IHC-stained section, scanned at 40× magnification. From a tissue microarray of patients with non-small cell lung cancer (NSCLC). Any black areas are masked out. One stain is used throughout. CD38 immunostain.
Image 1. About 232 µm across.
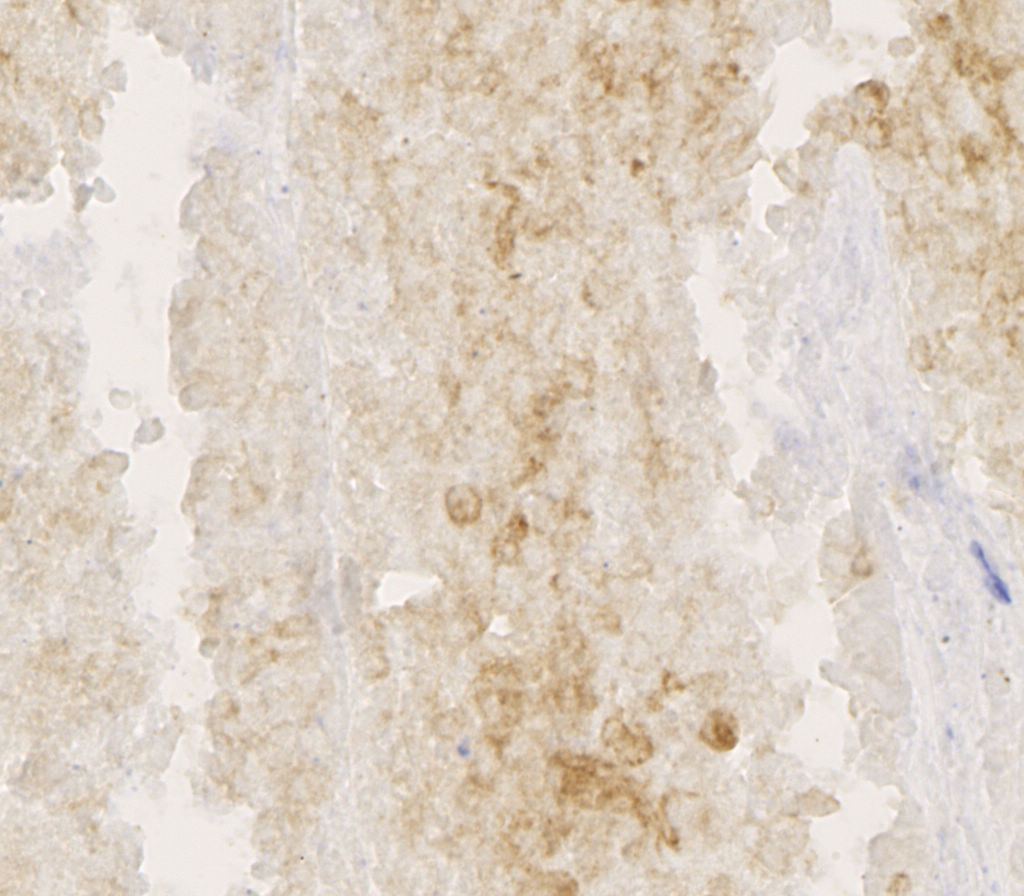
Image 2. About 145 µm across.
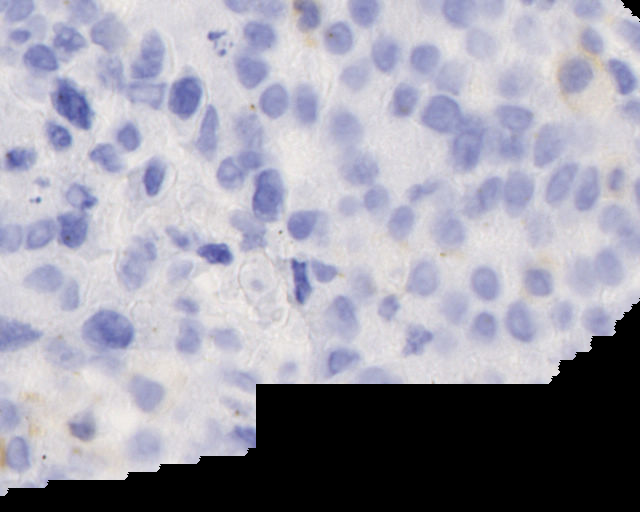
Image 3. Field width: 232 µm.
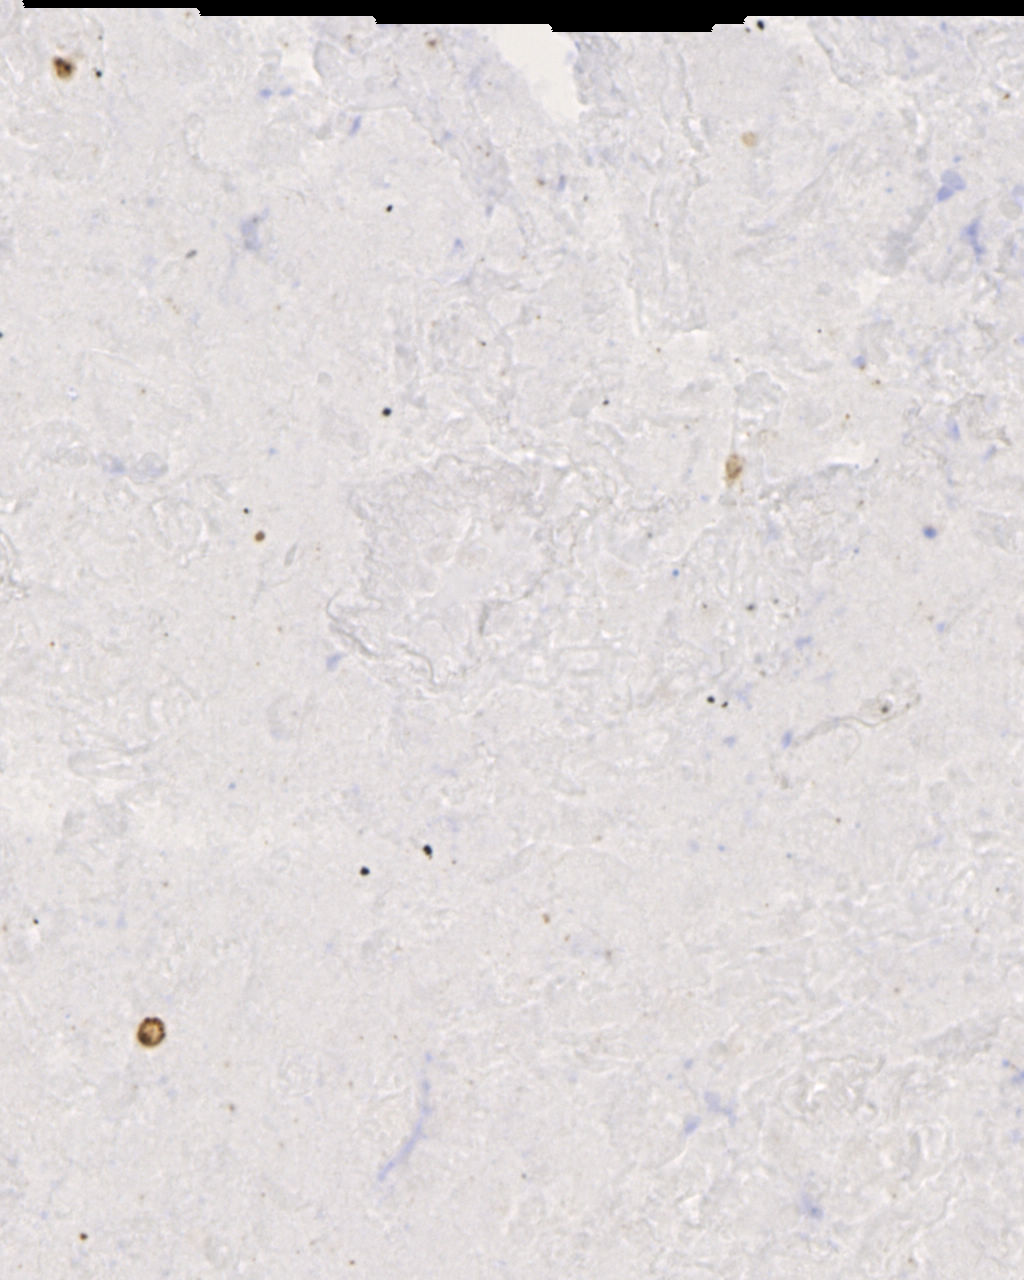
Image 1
The region was marked as necrosis.
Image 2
This field shows tumor cells.
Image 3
Tissue type: necrosis.